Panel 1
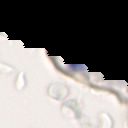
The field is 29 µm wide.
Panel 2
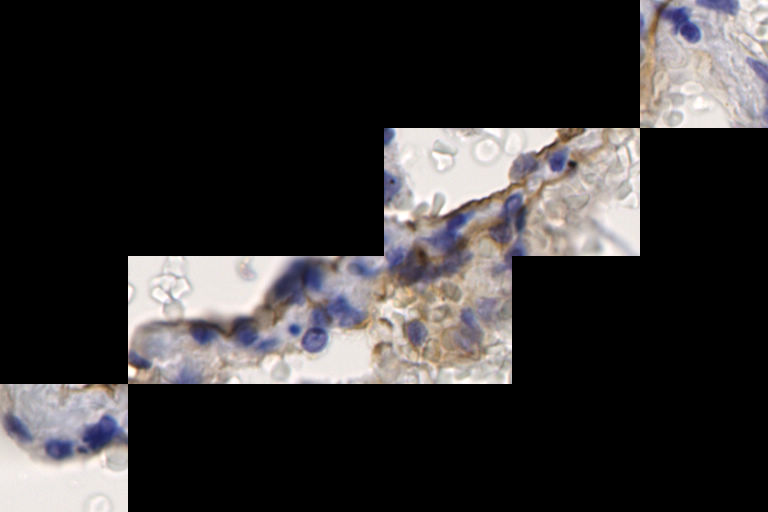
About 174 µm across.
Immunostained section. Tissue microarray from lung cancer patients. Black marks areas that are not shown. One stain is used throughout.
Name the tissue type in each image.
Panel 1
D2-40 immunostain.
Alveoli.
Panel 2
Alveoli.